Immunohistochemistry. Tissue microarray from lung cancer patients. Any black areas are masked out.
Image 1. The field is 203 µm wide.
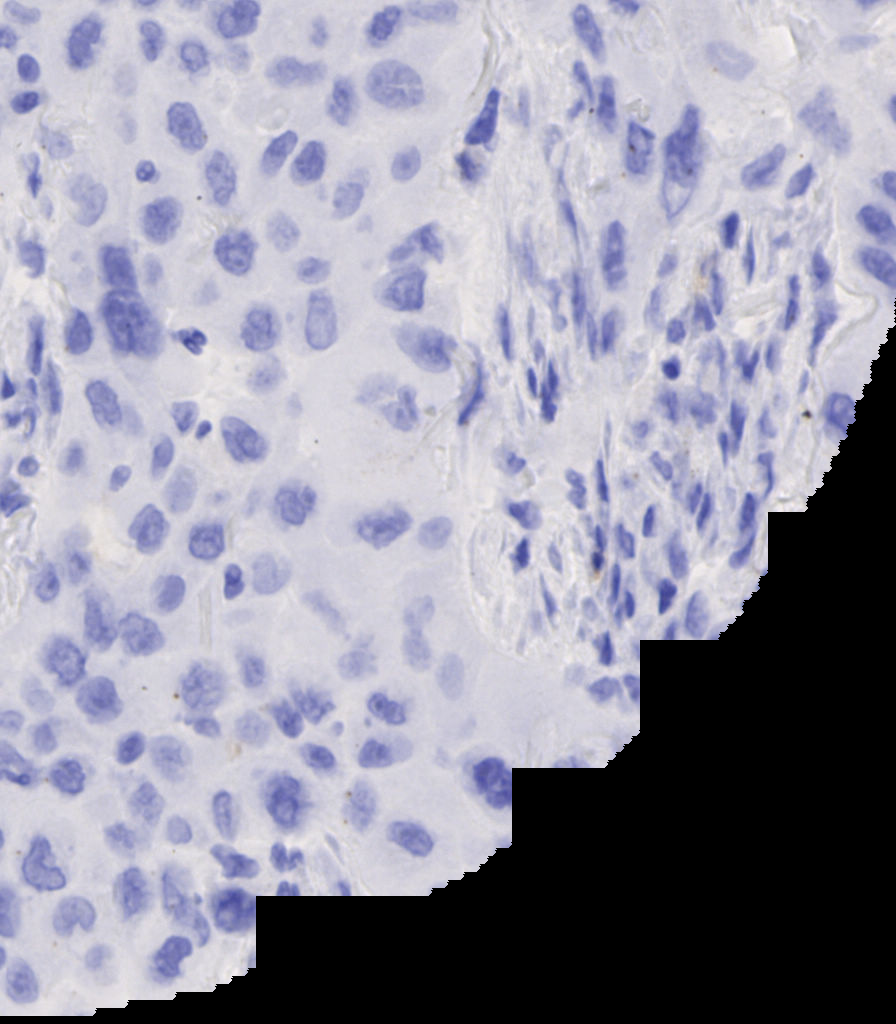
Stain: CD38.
Predominantly tumor cells.
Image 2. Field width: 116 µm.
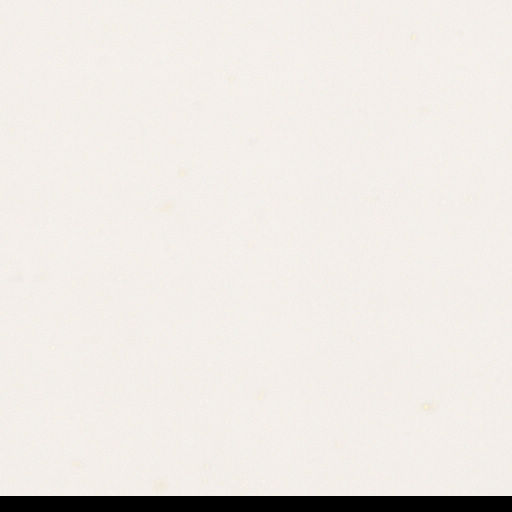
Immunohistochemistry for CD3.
Background.
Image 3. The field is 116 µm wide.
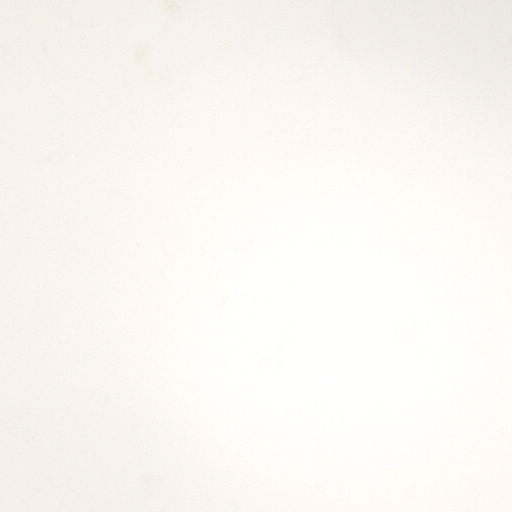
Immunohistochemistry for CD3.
Labeled "background".